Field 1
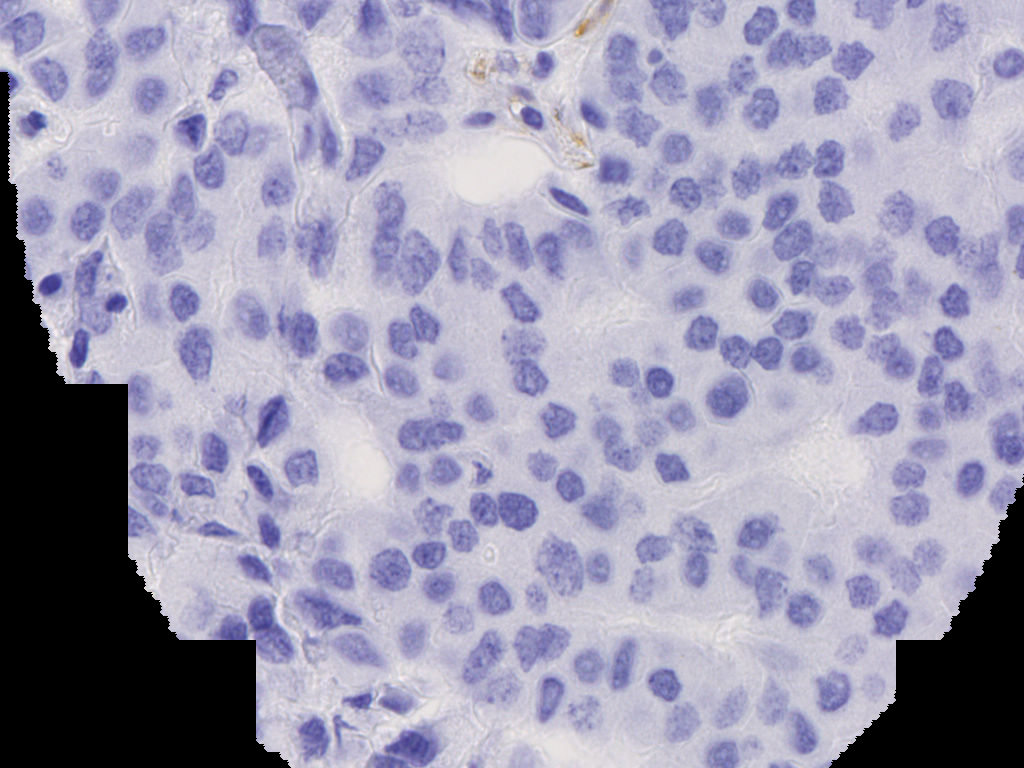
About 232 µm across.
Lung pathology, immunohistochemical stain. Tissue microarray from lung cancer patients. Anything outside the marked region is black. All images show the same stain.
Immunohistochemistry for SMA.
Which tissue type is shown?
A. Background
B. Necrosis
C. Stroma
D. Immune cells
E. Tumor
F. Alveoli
E. Tumor
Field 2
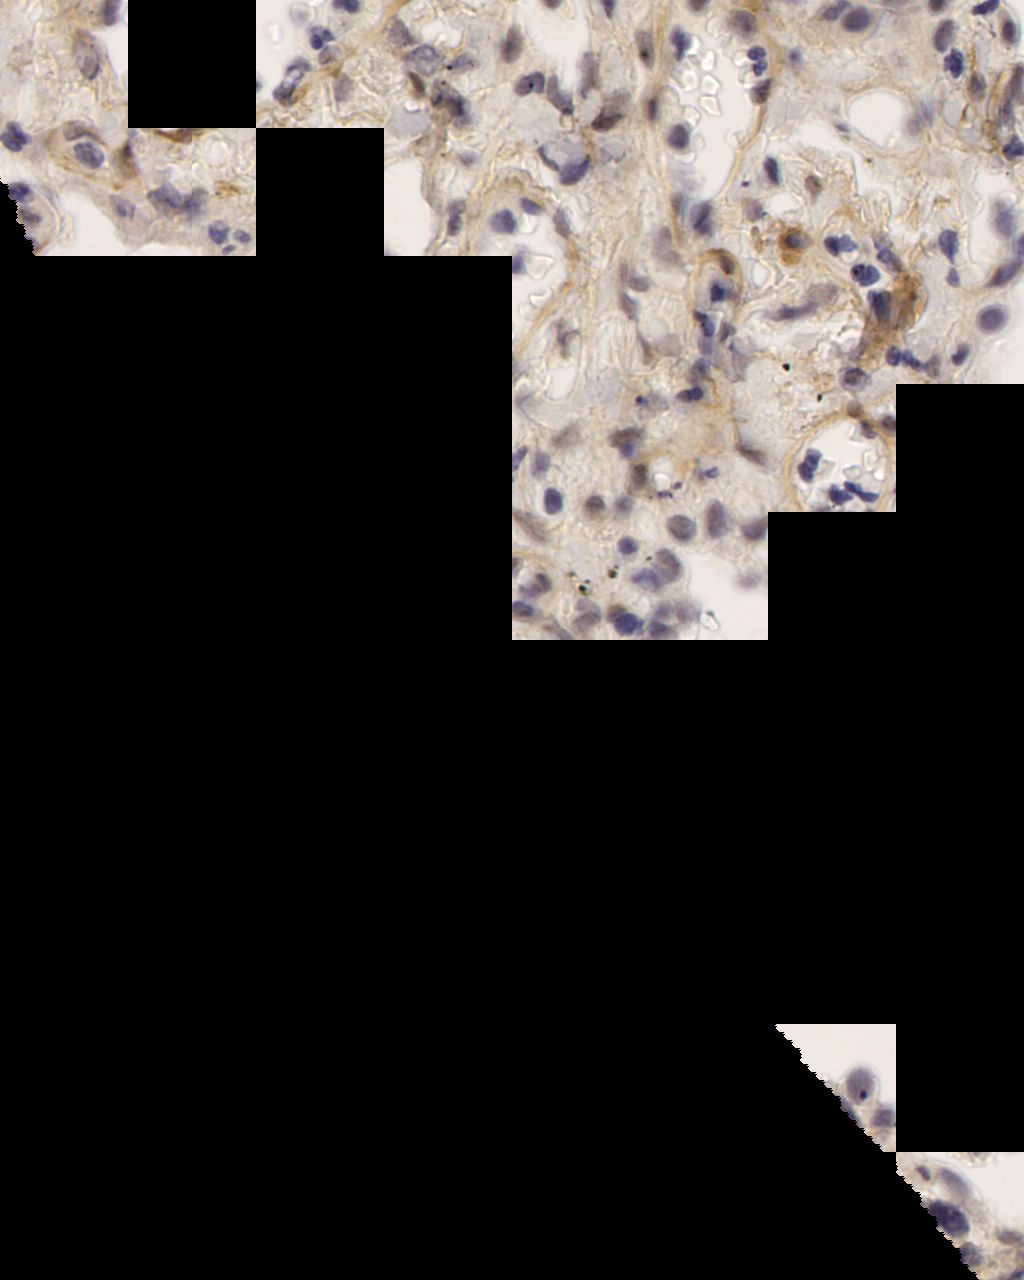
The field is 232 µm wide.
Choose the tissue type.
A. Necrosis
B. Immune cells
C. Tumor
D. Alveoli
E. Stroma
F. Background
D. Alveoli